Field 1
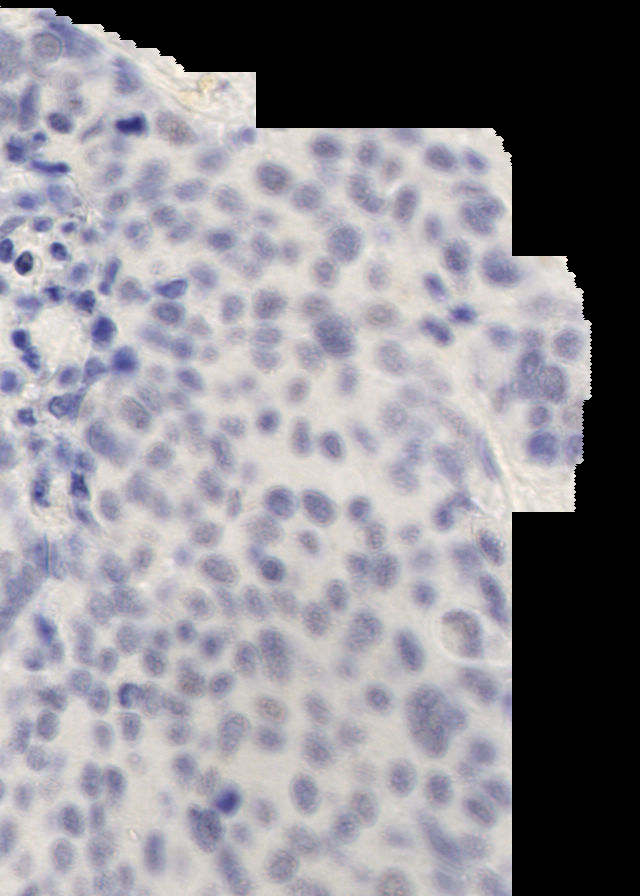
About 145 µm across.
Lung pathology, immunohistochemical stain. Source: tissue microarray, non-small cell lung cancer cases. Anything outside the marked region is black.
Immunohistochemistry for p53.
{"tissue": "tumor"}
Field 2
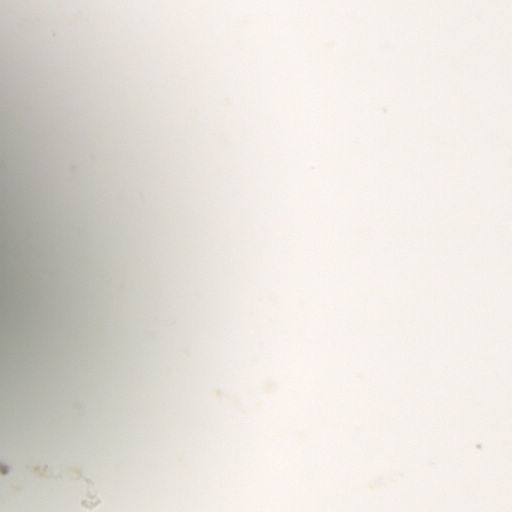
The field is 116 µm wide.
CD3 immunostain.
{"tissue": "background"}
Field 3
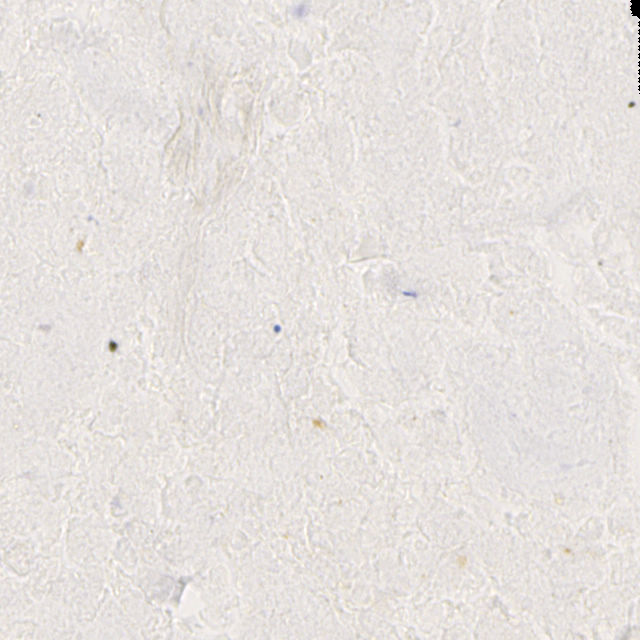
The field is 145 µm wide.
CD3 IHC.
{"tissue": "necrosis"}
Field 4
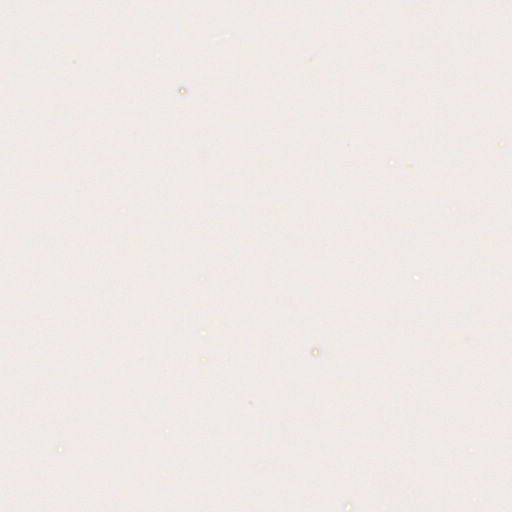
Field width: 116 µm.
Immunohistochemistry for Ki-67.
{"tissue": "background"}